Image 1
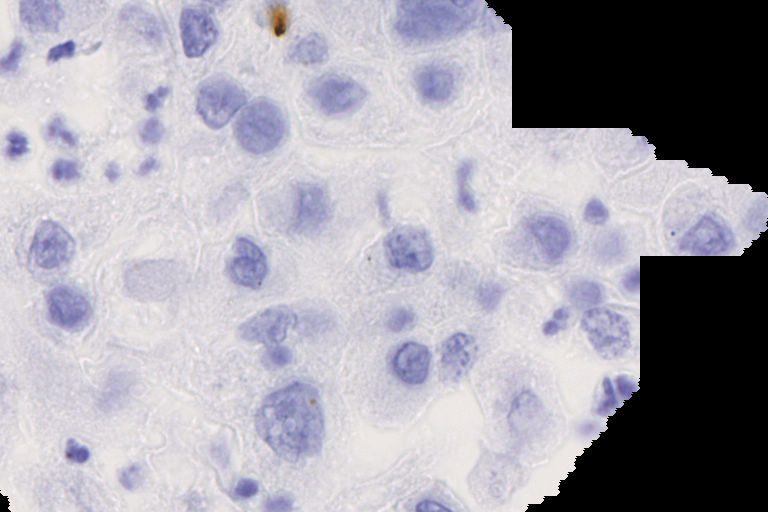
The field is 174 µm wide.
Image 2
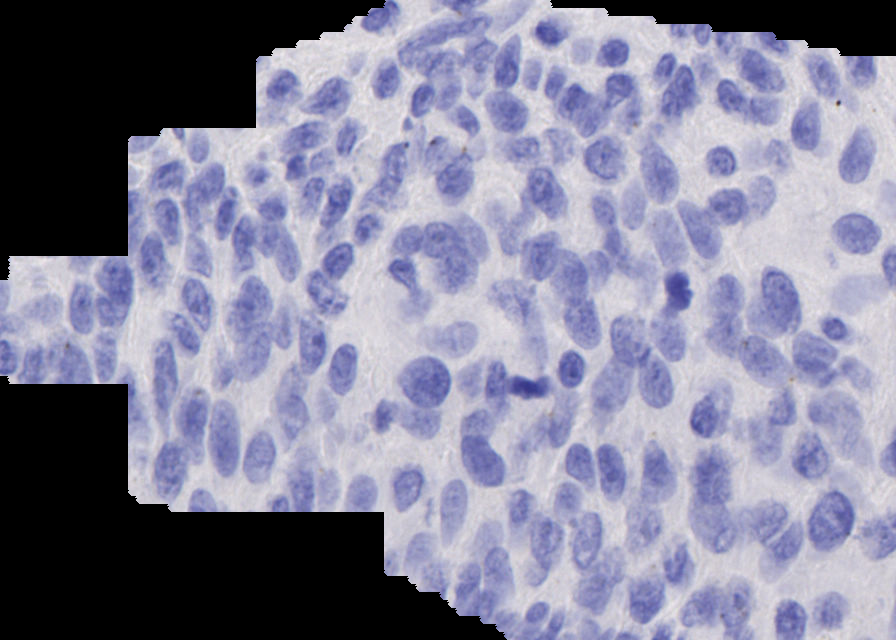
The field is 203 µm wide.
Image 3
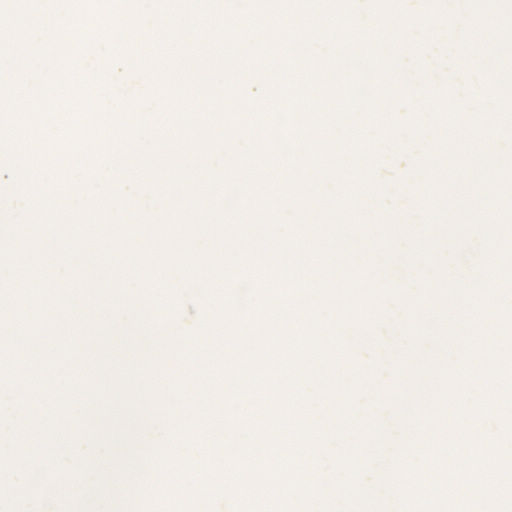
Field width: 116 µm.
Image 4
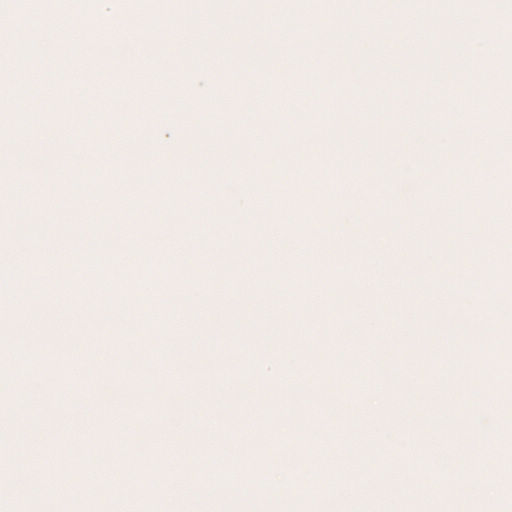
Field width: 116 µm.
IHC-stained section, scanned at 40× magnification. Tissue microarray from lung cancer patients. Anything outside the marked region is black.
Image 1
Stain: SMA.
The region was marked as tumor.
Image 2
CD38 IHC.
Tissue type: tumor.
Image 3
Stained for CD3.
Tissue type: background.
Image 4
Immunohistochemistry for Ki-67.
Tissue type: background.